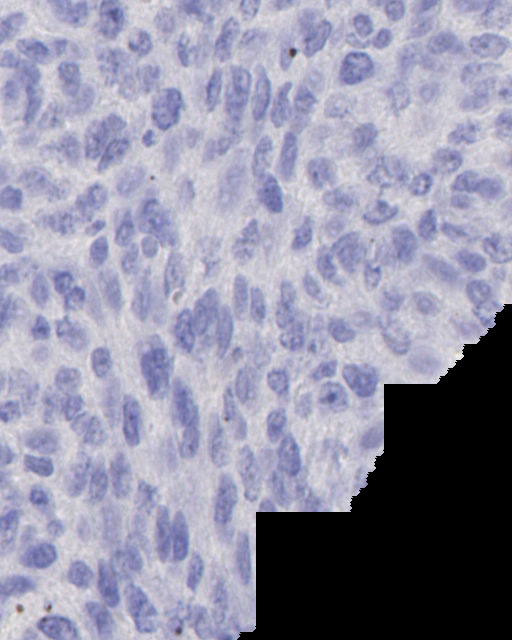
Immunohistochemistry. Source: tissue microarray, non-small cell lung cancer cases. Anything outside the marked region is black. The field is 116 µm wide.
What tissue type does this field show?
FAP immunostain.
Tumor.